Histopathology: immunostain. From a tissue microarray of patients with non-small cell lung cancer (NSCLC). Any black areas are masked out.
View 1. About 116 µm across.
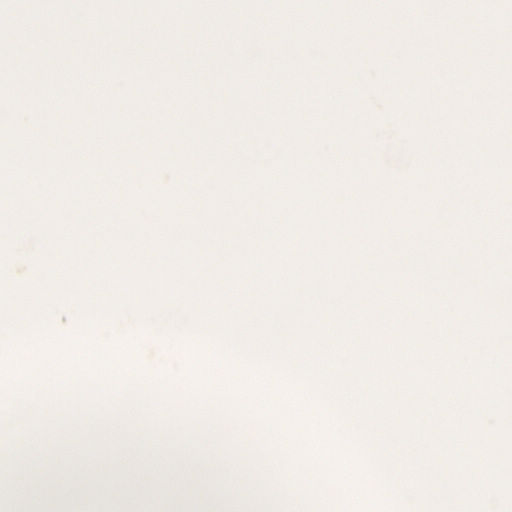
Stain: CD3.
Background.
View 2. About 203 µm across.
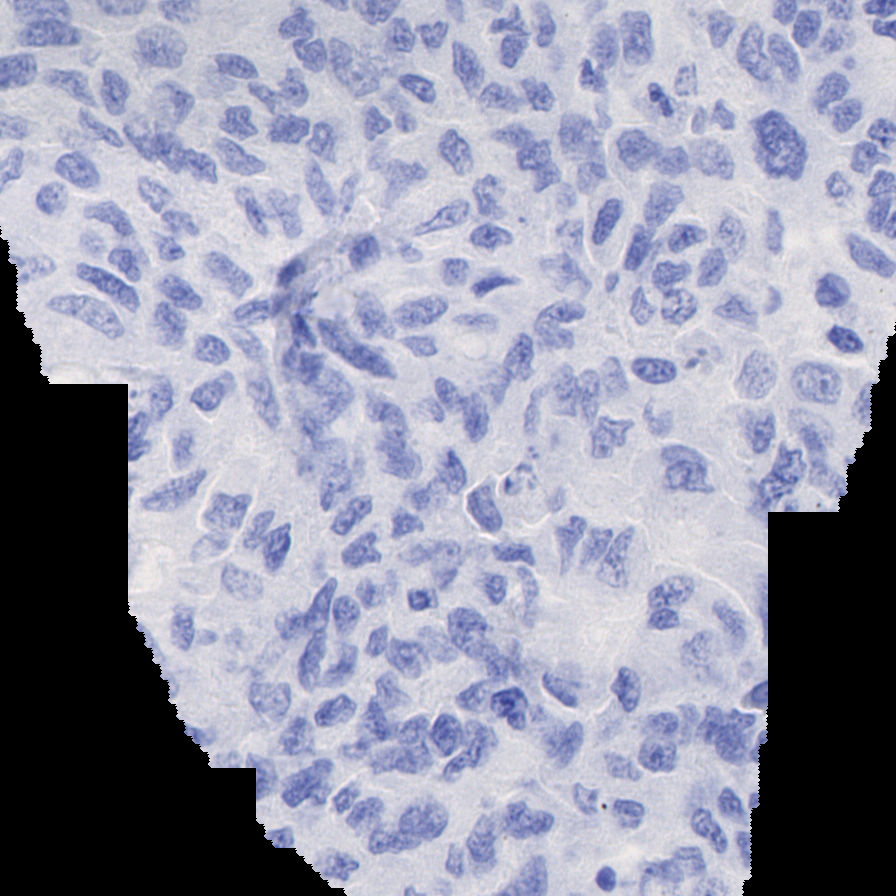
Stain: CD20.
Tissue type: tumor tissue.
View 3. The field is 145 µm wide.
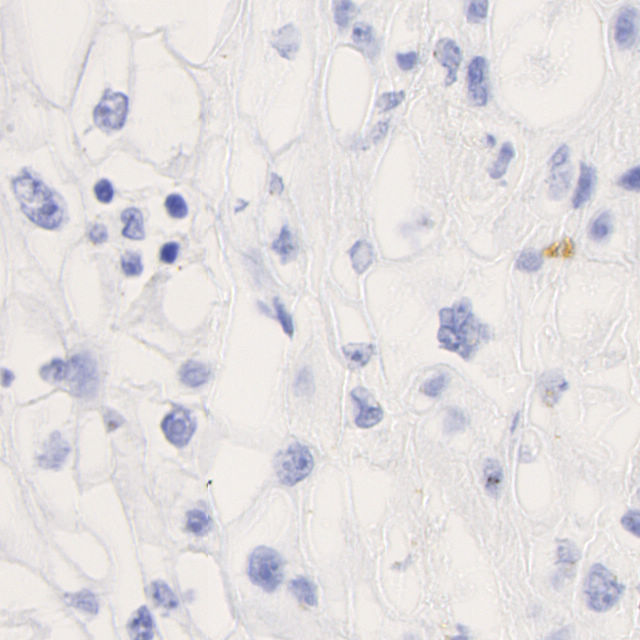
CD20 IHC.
Tissue type: tumor tissue.
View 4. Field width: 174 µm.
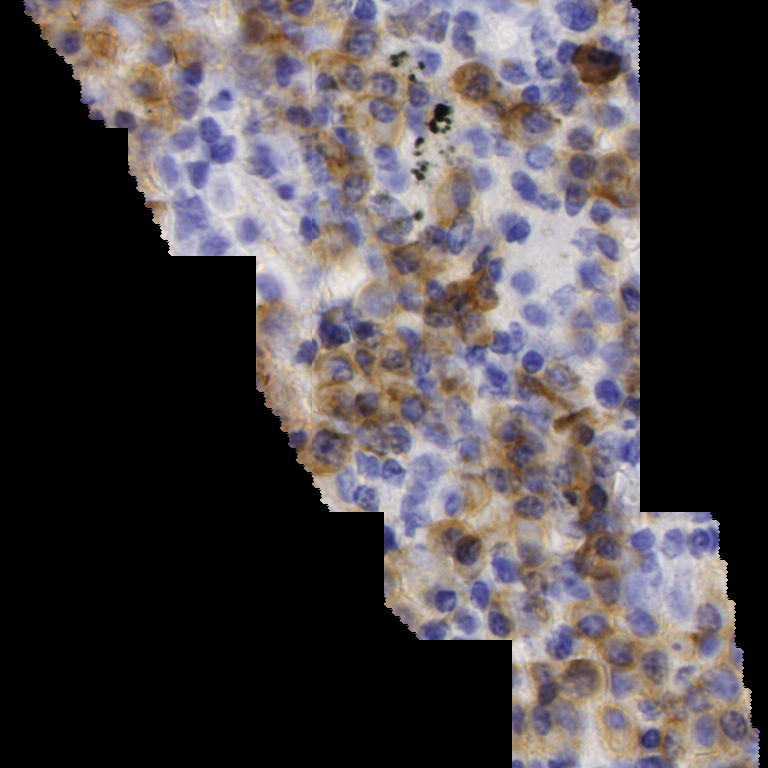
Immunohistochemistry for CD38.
Predominantly immune cells.